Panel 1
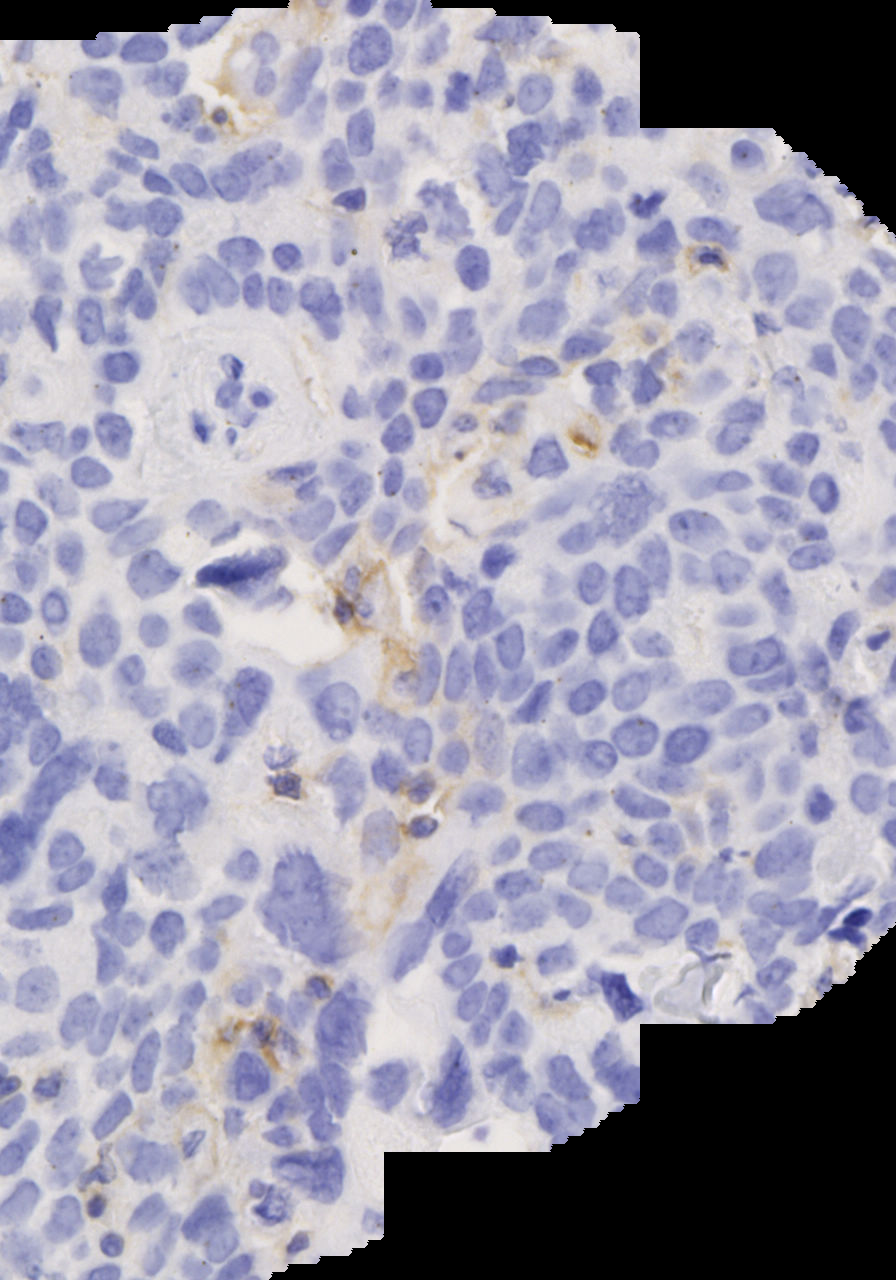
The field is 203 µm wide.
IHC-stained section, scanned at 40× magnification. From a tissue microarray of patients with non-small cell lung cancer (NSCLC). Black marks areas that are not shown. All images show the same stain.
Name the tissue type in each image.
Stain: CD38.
Tumor.
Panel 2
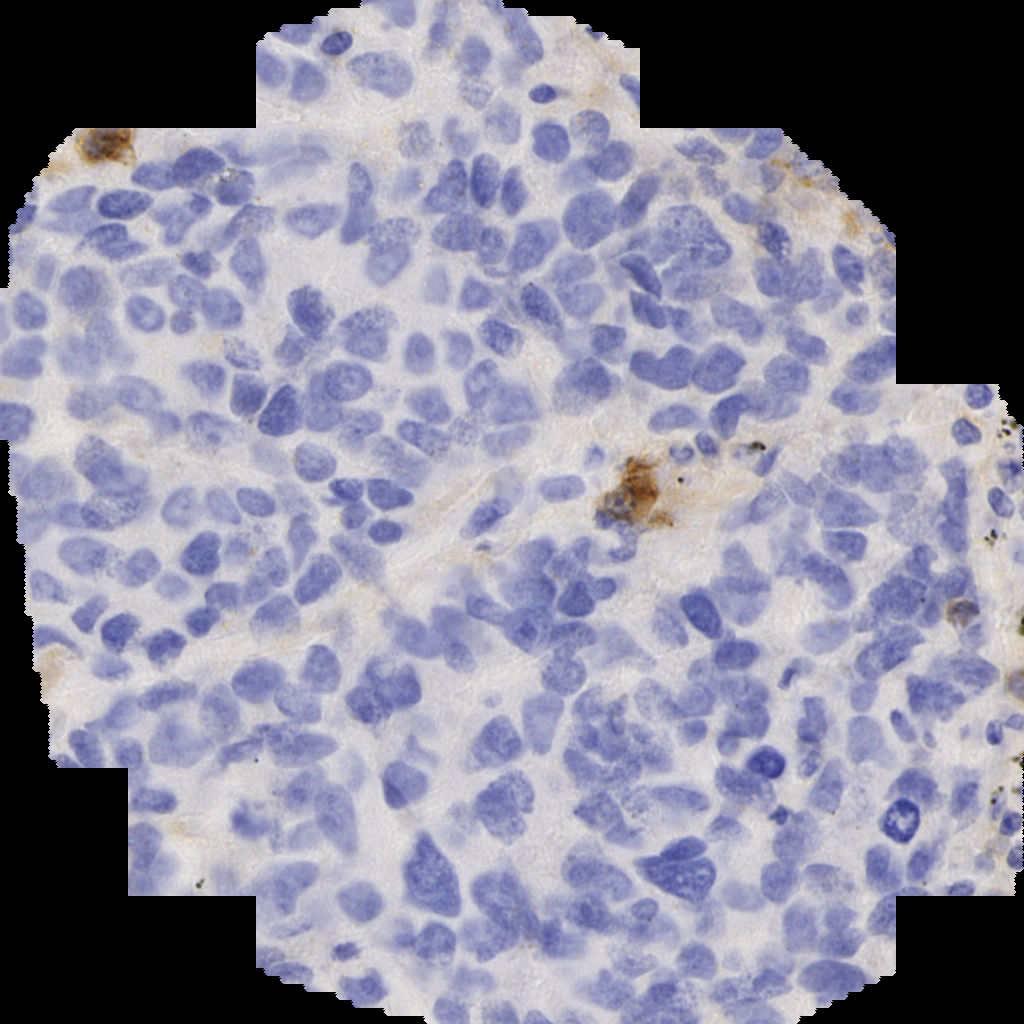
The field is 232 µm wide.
Tumor.
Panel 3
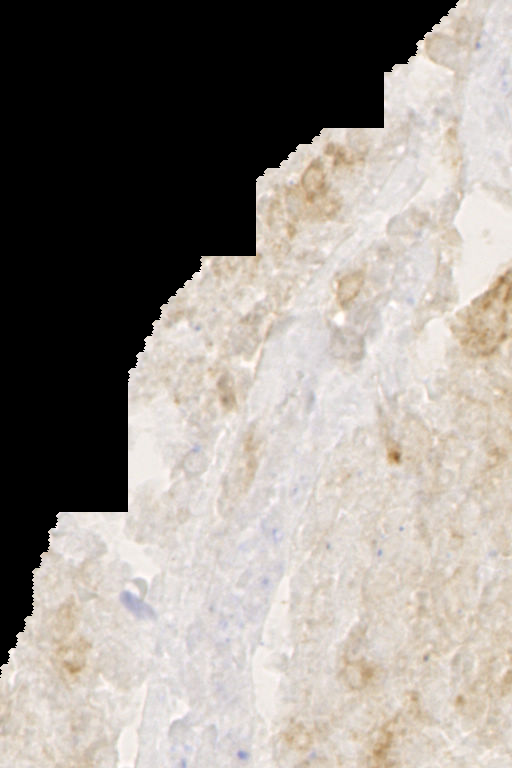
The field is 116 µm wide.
Necrotic tissue.